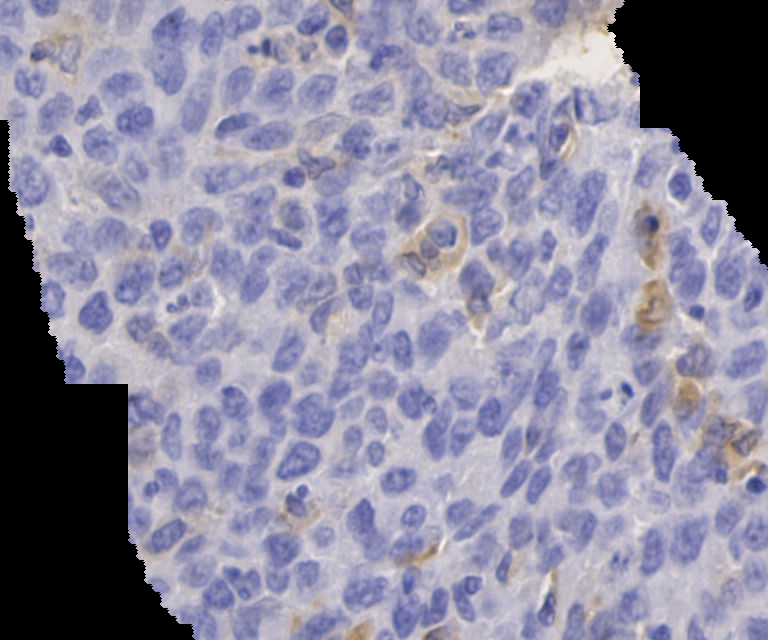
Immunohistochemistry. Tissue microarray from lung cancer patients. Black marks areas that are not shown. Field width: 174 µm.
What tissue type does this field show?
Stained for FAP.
Tumor cells.